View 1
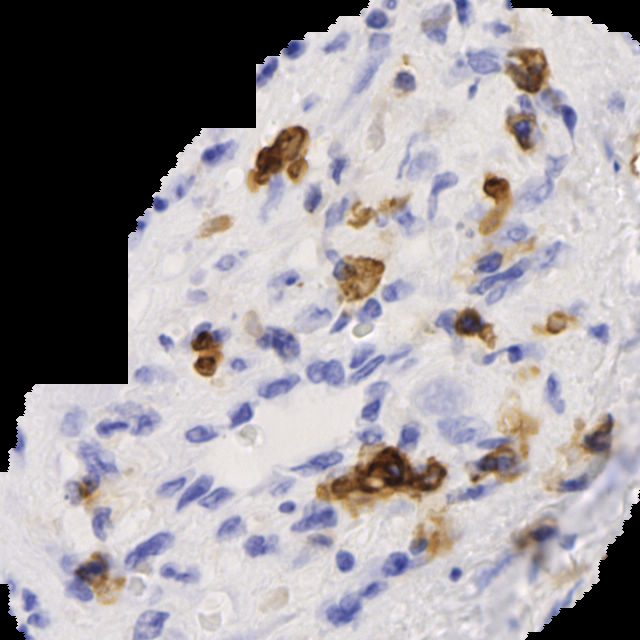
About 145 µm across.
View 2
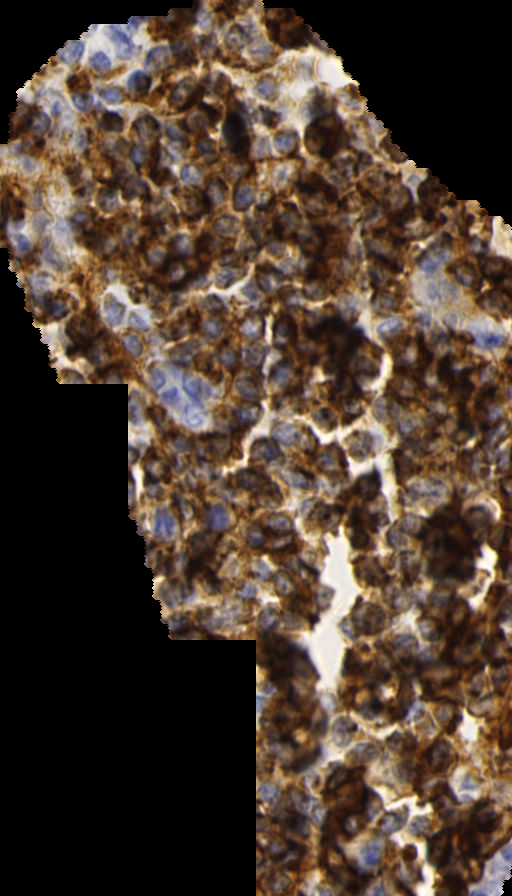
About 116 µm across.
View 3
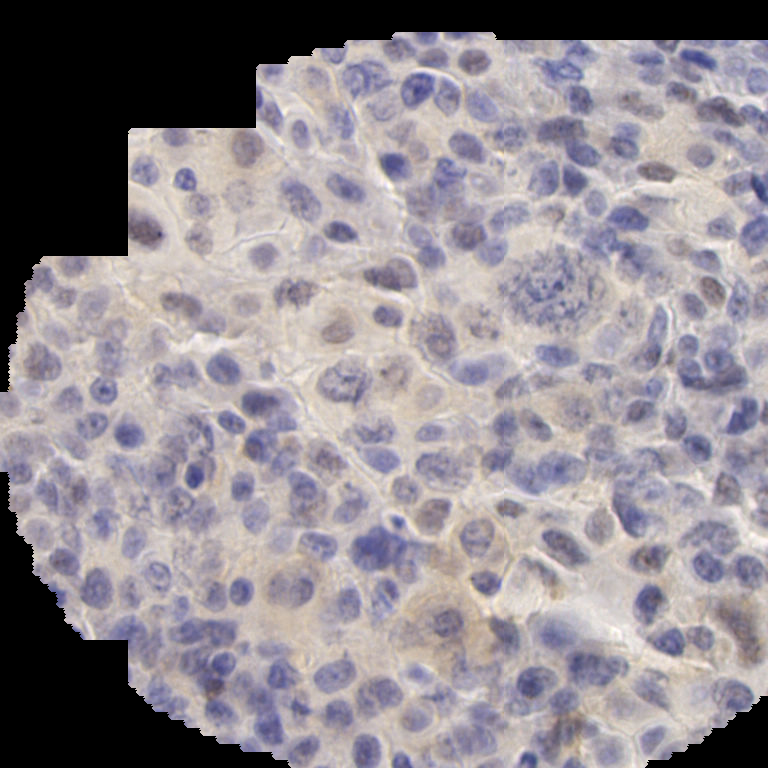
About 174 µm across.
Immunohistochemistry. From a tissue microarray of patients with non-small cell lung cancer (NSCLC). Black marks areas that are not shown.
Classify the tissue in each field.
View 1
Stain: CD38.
Stromal tissue.
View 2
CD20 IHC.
Immune cells.
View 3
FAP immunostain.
Tumor.